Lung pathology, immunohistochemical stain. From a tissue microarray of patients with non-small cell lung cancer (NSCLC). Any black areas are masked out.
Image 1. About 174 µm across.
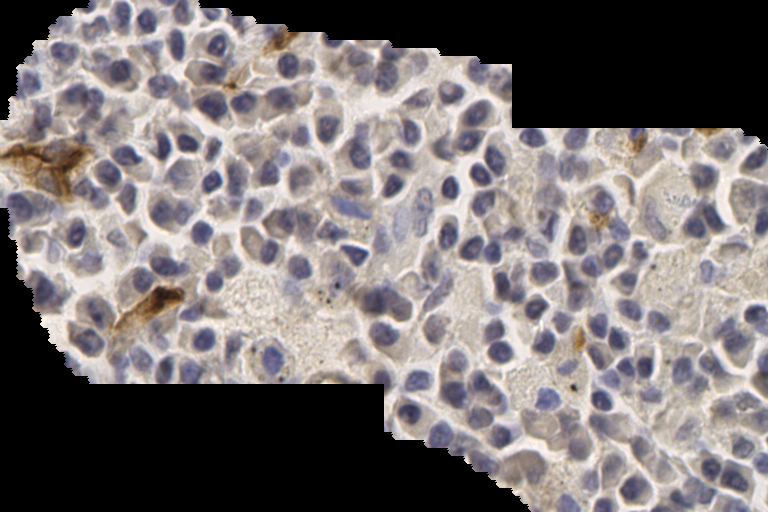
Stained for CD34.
Immune cells.
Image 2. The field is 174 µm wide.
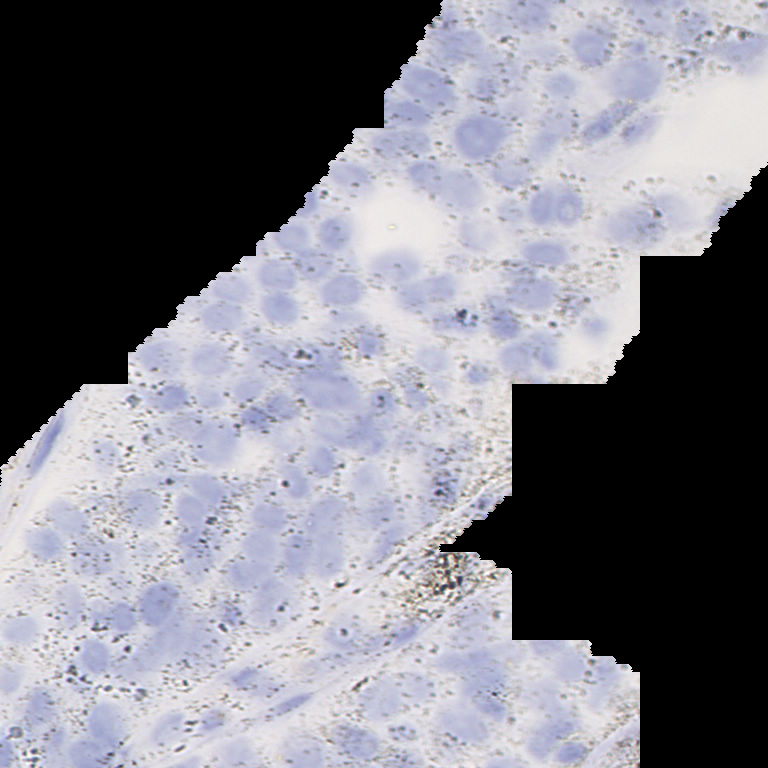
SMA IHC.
Predominantly tumor cells.
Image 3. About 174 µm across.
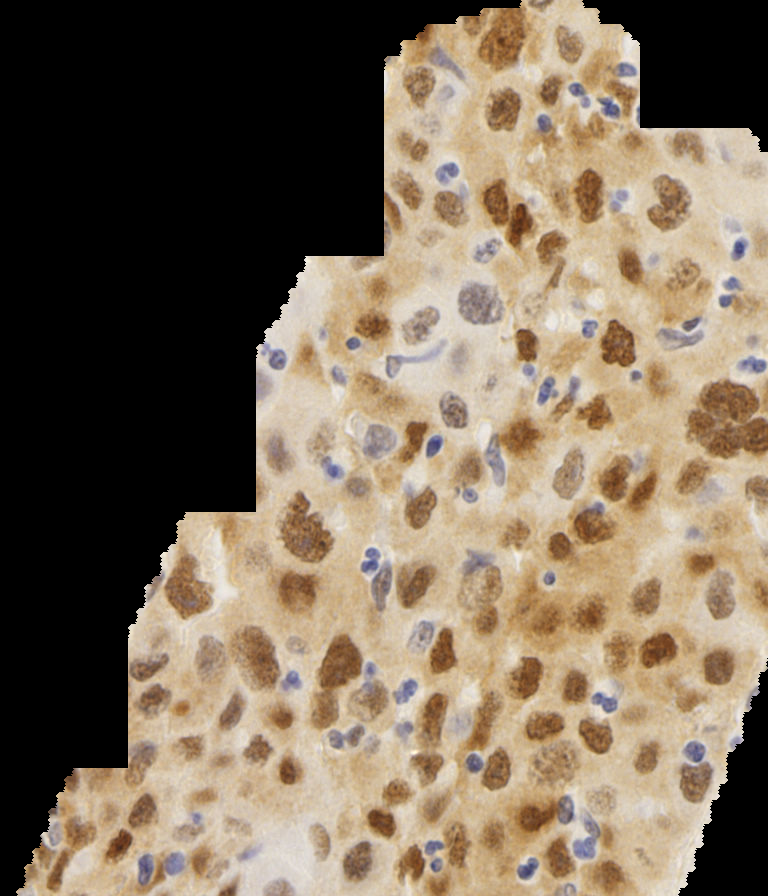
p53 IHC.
The region was marked as tumor cells.
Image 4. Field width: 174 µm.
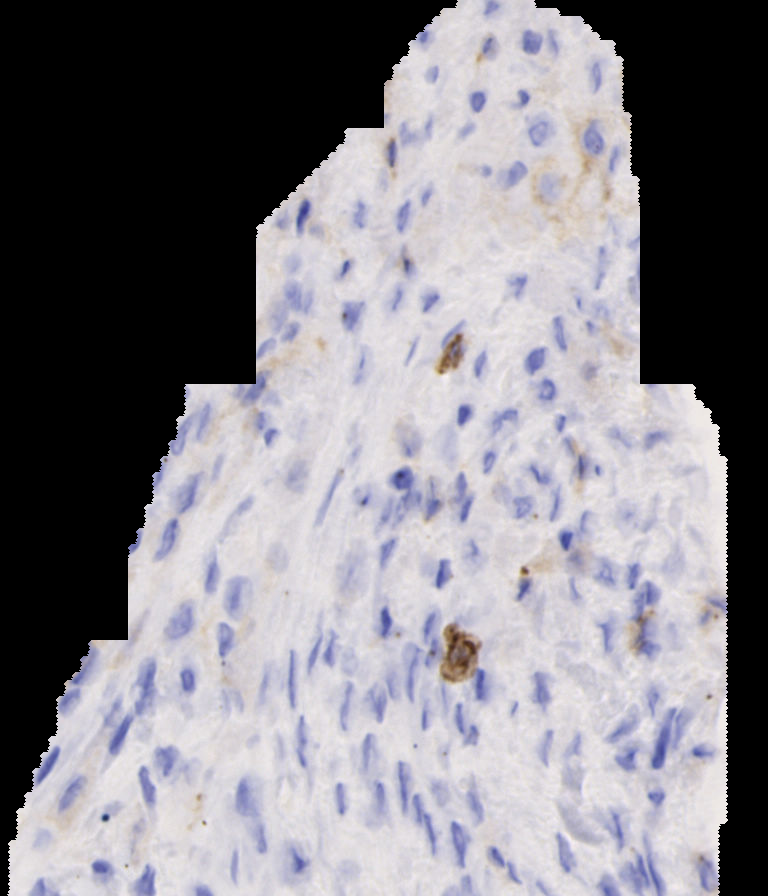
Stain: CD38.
Tissue type: stromal tissue.